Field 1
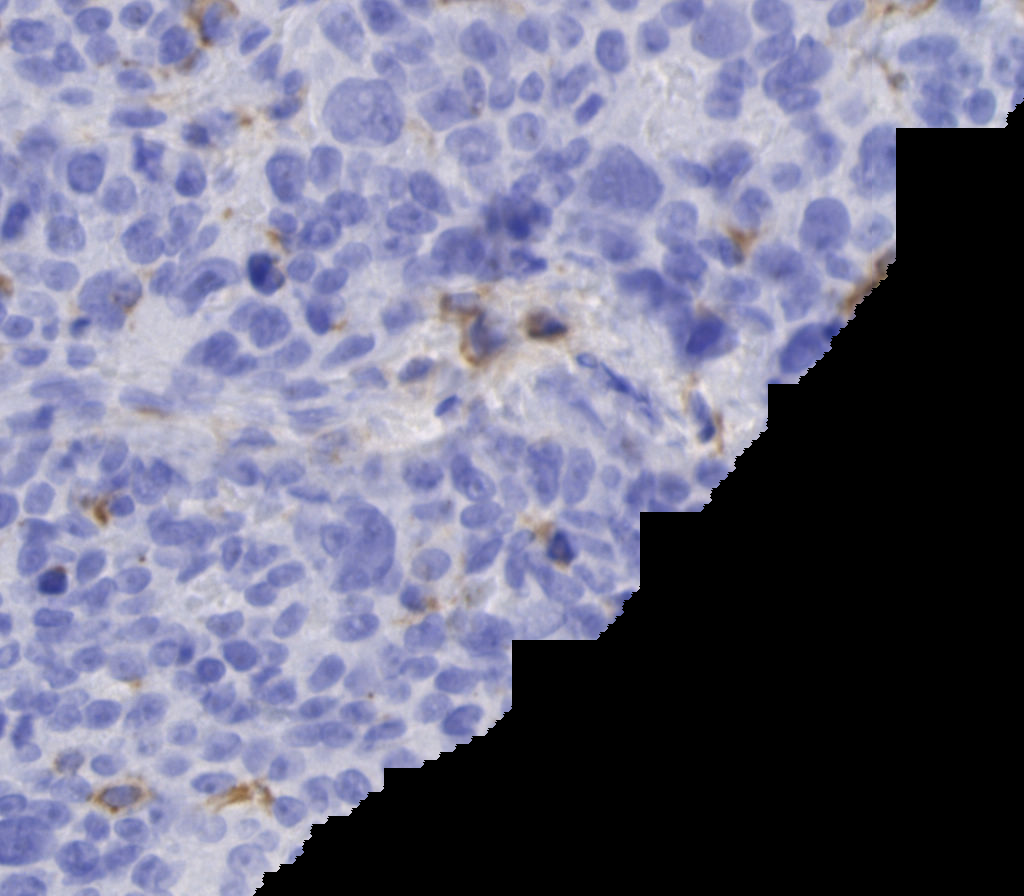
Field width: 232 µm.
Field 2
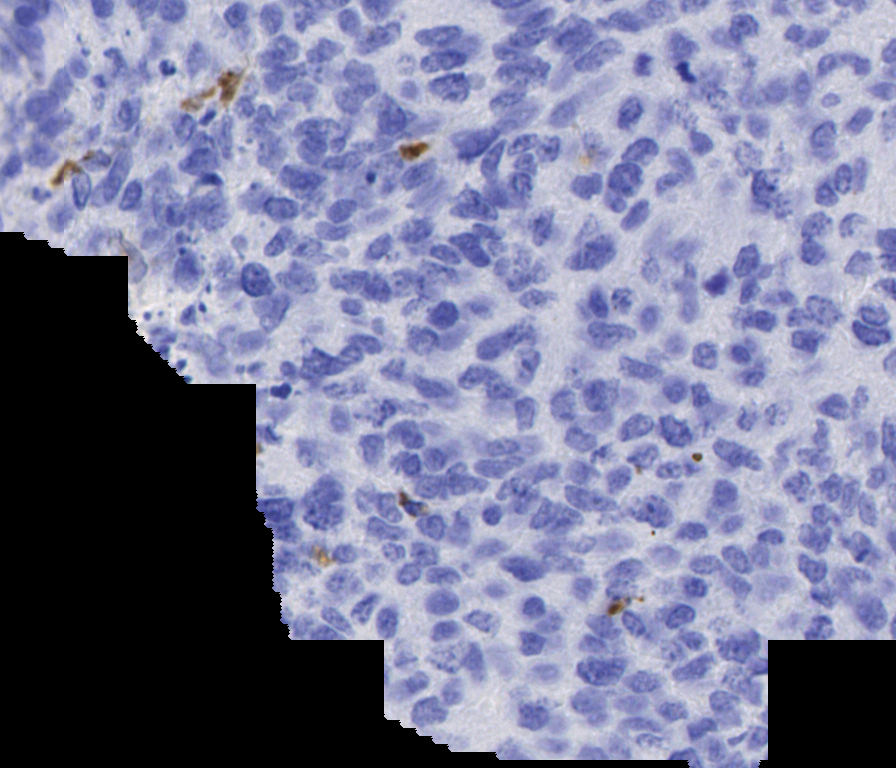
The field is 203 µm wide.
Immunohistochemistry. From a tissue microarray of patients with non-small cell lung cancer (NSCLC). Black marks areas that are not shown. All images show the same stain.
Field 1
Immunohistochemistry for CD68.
Tumor.
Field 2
The region was marked as tumor.